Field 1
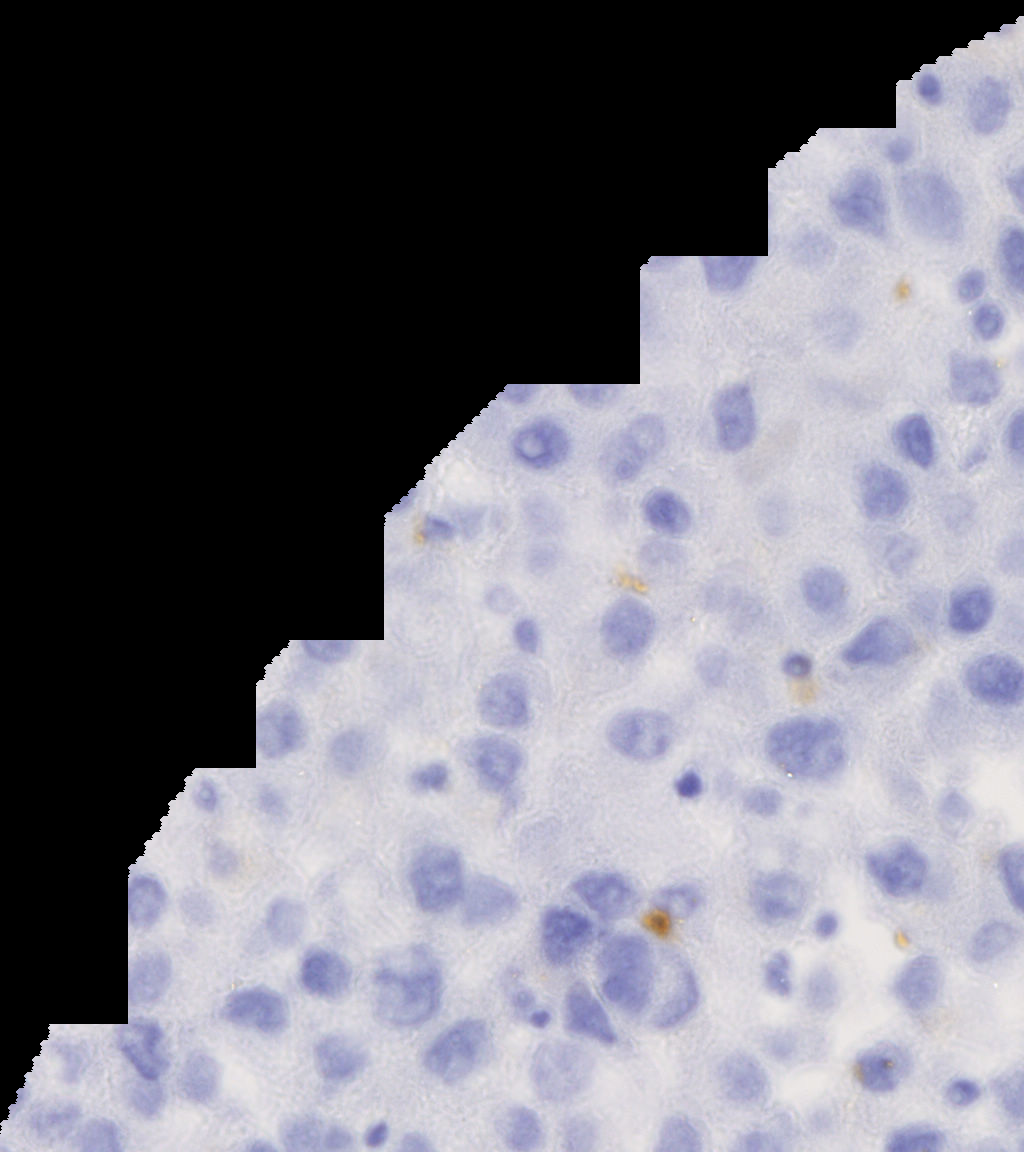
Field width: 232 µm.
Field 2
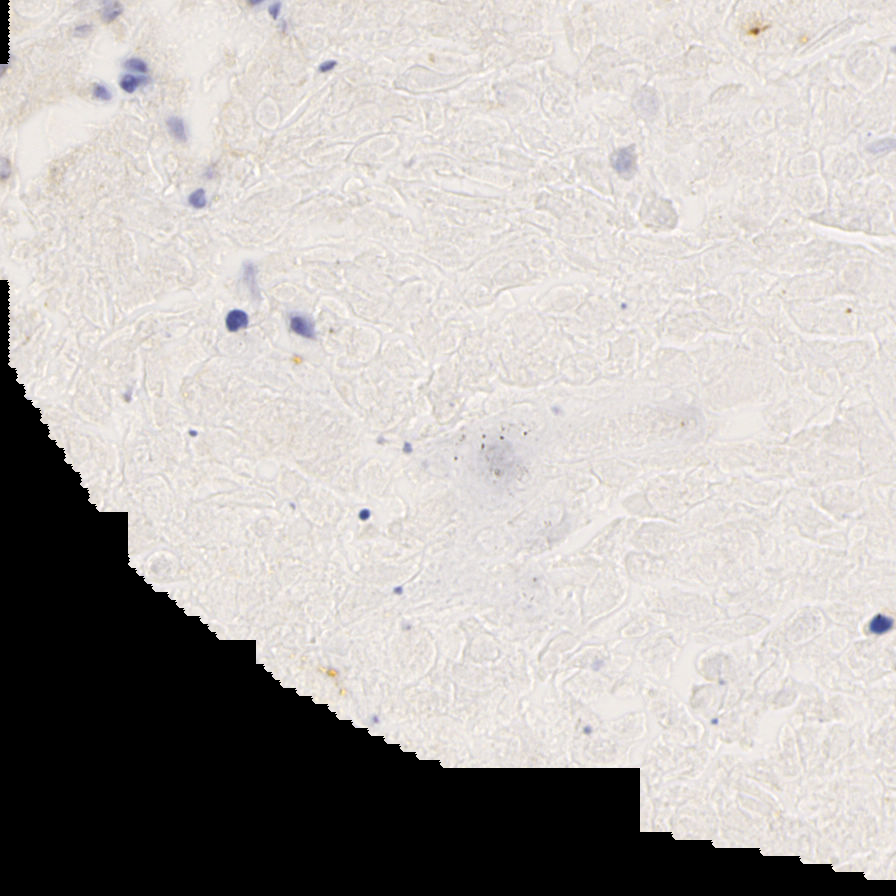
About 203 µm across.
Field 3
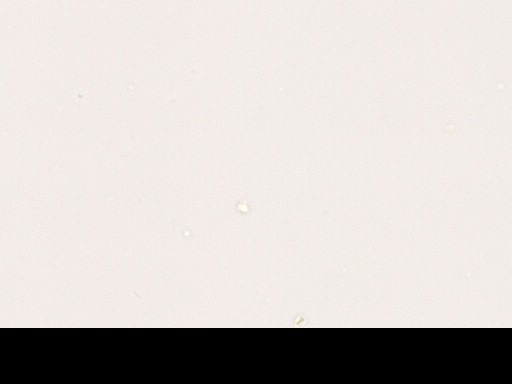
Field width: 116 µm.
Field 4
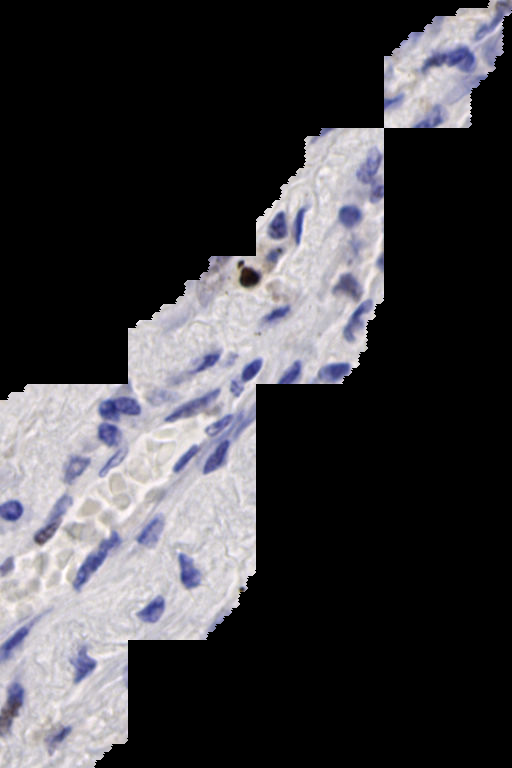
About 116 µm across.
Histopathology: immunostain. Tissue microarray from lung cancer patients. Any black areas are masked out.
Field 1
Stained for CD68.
Tumor cells.
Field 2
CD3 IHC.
The field consists mainly of necrosis.
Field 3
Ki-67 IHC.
Background.
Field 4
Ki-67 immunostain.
The region was marked as stromal tissue.